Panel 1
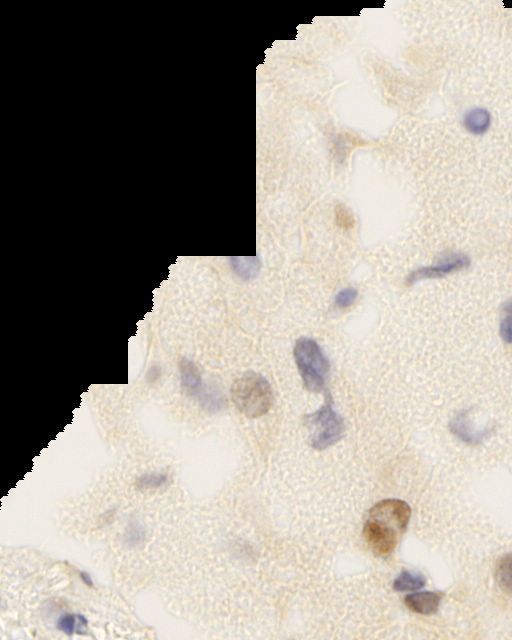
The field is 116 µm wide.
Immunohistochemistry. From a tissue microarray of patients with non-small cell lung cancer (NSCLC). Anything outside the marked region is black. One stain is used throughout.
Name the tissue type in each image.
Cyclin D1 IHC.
Tumor tissue.
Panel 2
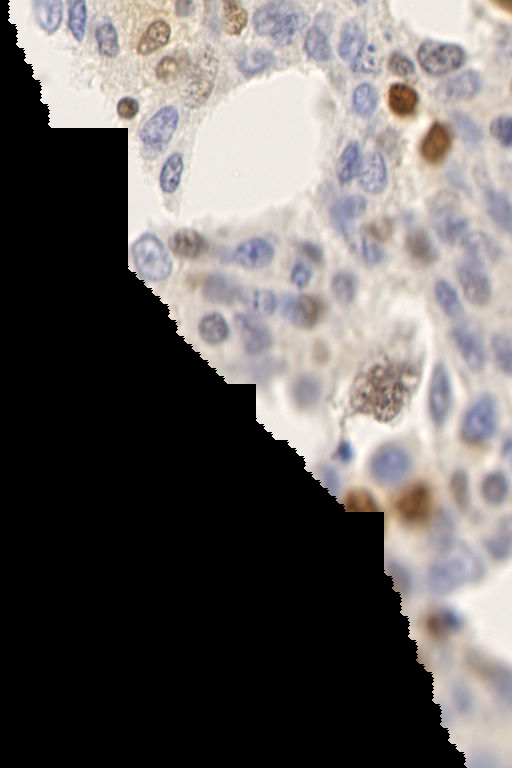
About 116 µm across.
Tumor tissue.